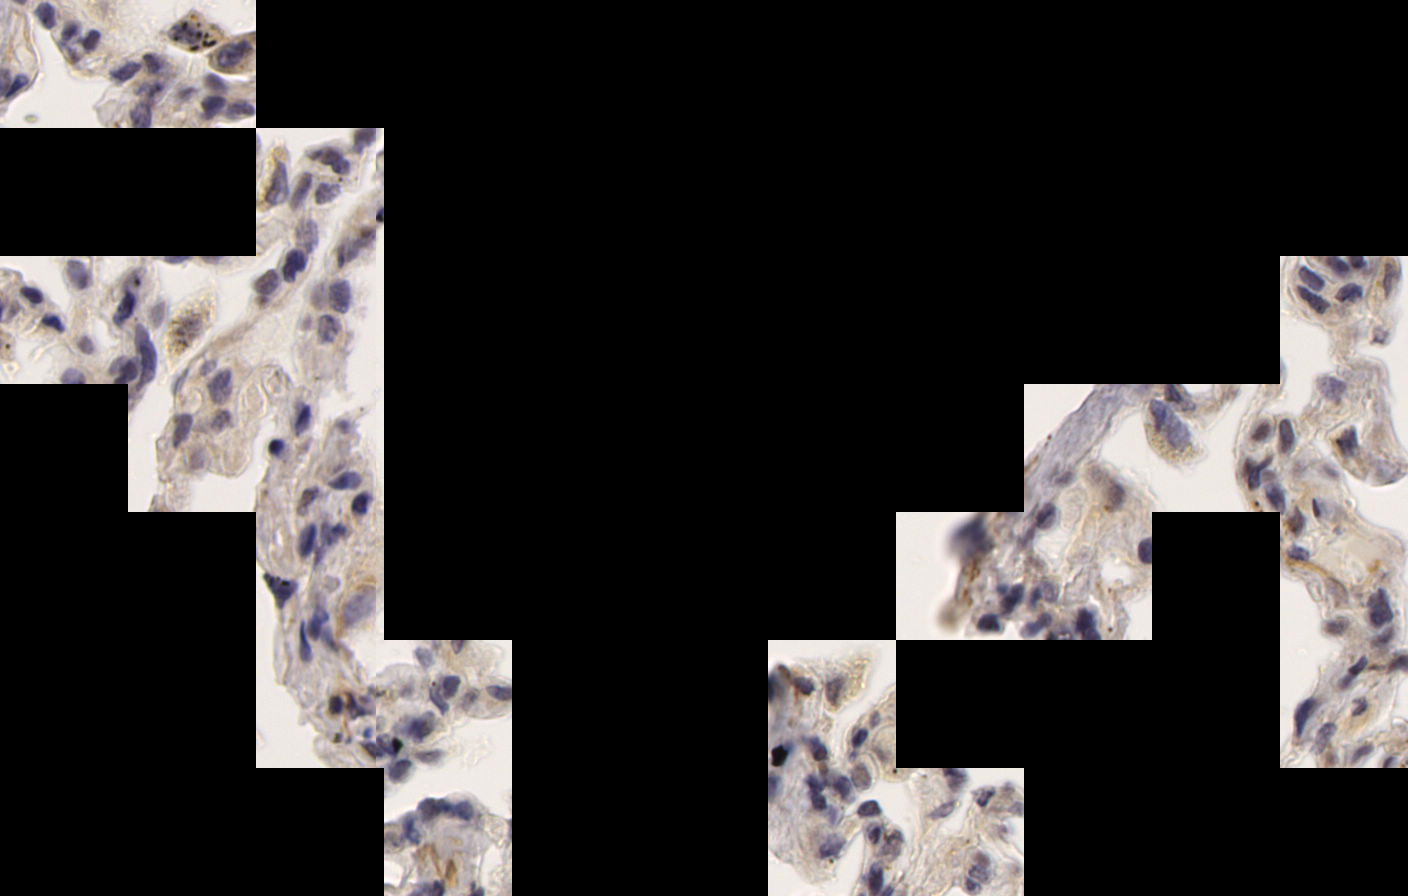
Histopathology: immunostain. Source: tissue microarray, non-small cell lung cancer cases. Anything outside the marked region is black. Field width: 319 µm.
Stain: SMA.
The field consists mainly of alveolar tissue.